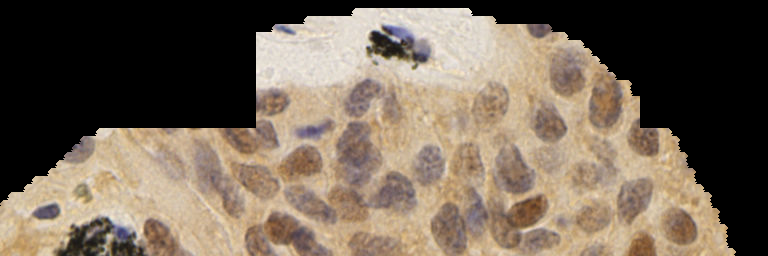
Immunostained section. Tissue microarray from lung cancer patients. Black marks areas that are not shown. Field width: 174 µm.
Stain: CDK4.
Tumor.